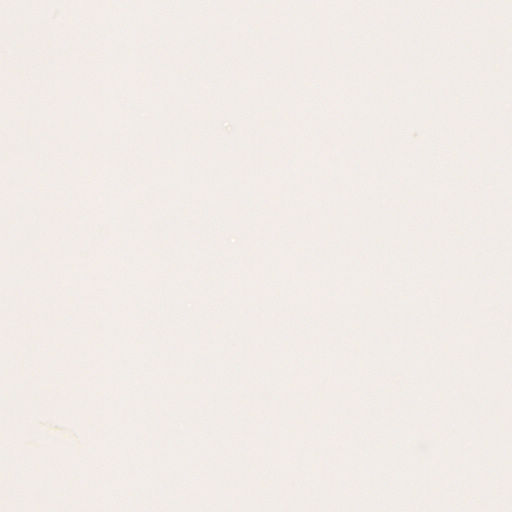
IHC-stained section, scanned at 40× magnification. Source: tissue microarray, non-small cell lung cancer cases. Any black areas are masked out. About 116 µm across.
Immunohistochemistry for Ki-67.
Labeled "background".